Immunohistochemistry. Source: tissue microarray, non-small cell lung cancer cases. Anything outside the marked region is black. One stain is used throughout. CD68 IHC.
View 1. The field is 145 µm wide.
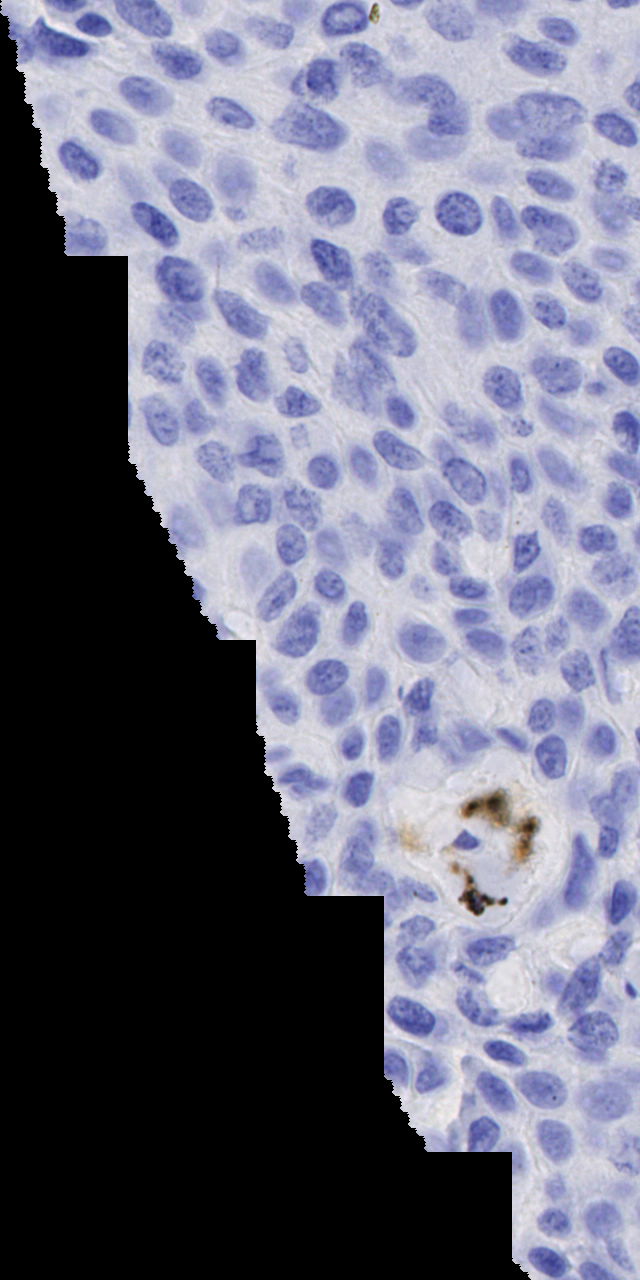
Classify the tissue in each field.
Tumor tissue.
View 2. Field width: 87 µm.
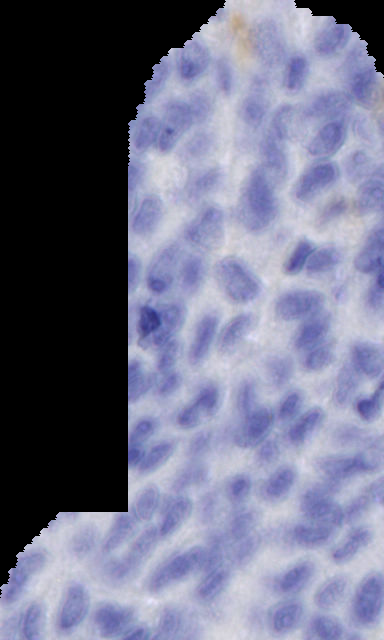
Tumor tissue.
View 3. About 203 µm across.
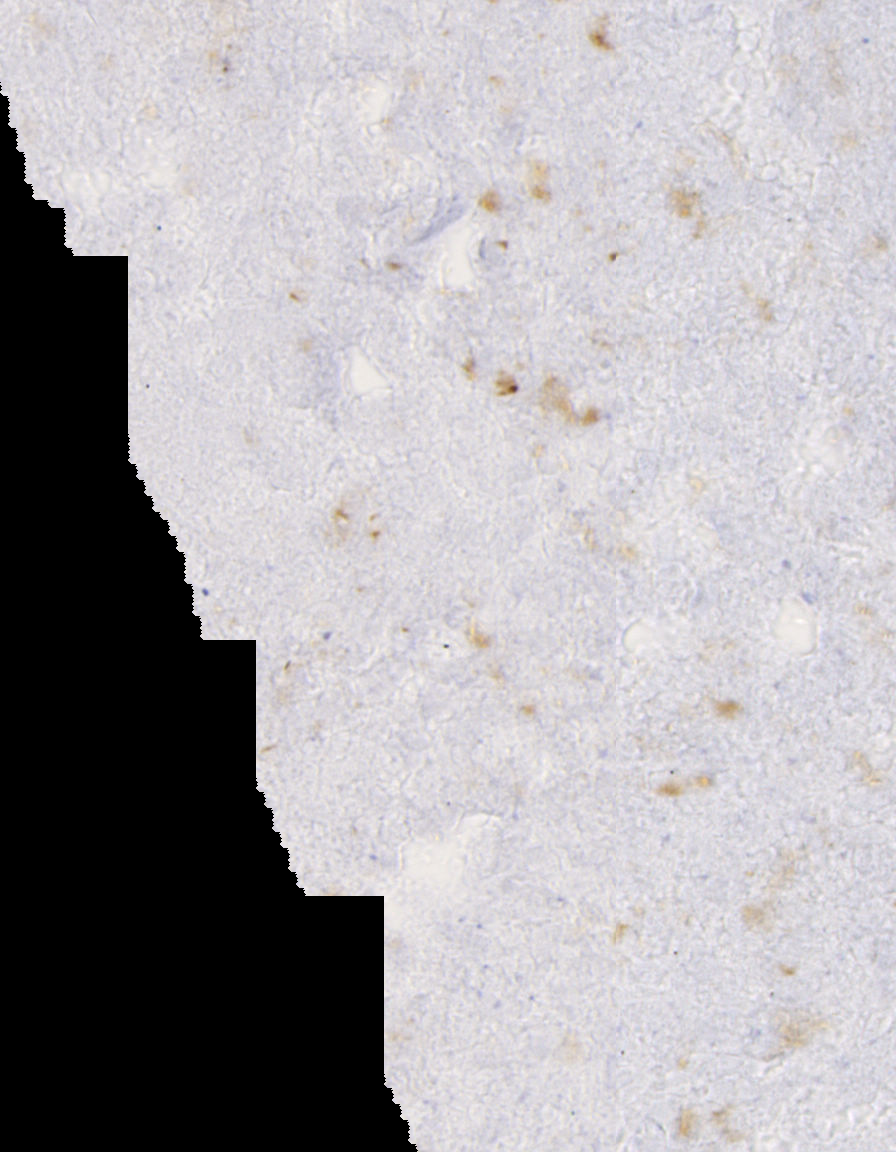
Necrotic tissue.